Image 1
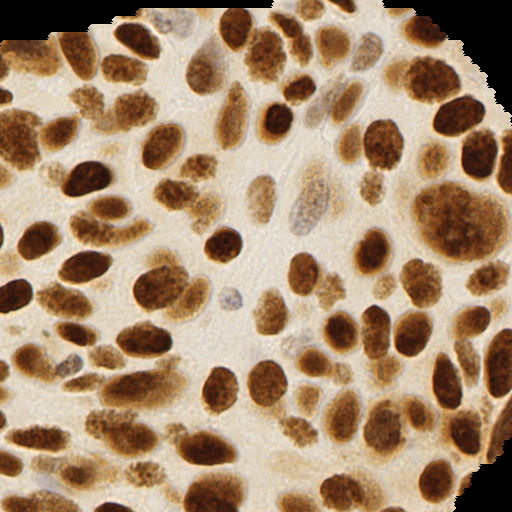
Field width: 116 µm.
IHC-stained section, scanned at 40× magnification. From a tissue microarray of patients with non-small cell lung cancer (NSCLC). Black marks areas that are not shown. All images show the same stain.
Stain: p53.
{"tissue": "tumor"}
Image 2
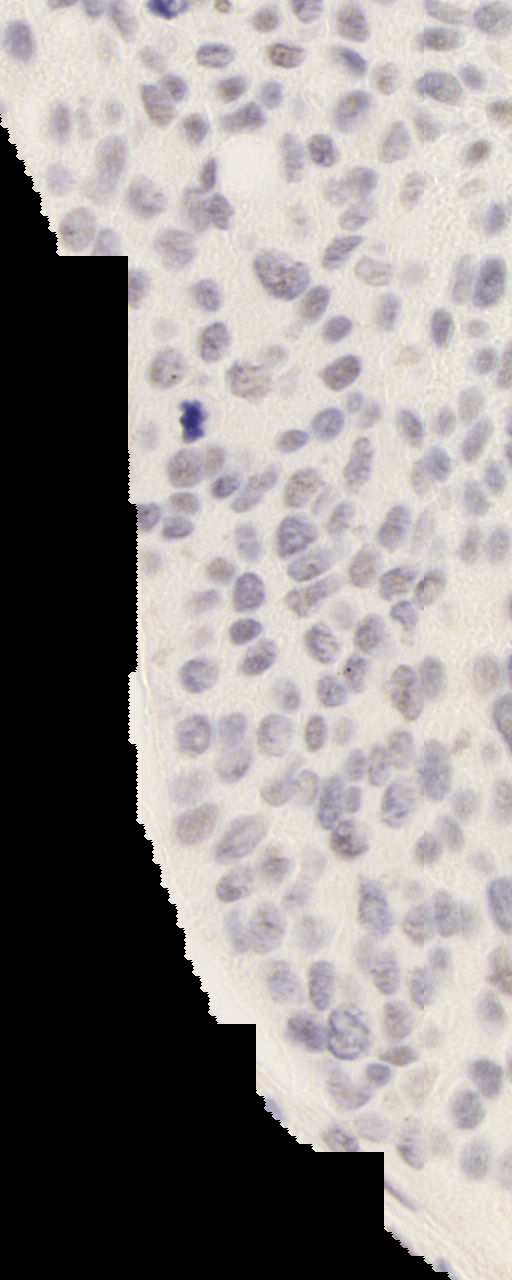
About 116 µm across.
{"tissue": "tumor"}
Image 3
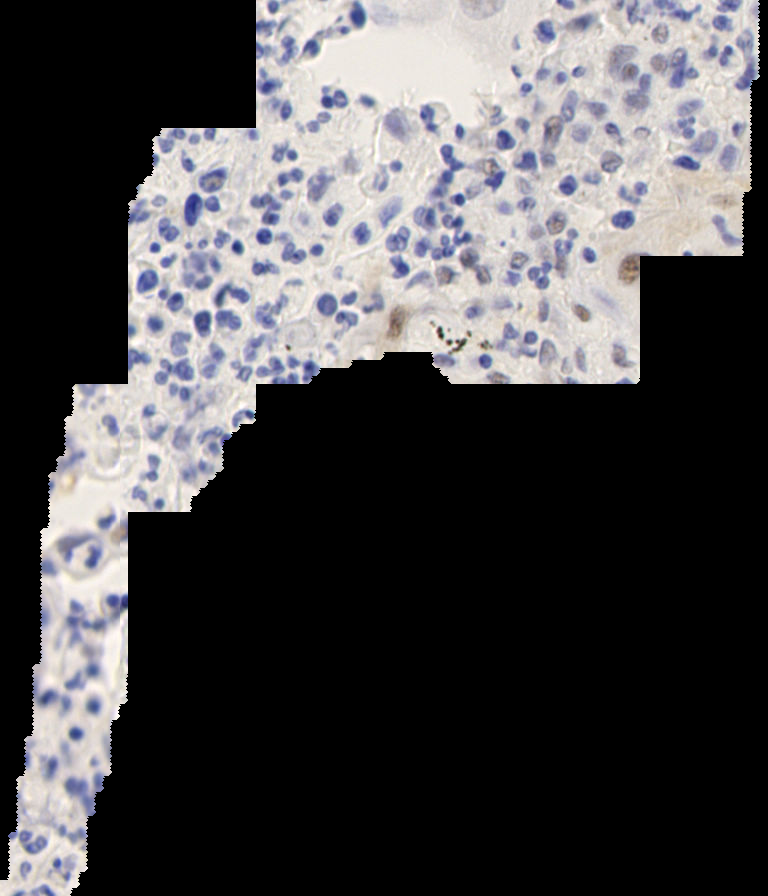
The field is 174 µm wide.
{"tissue": "stroma"}
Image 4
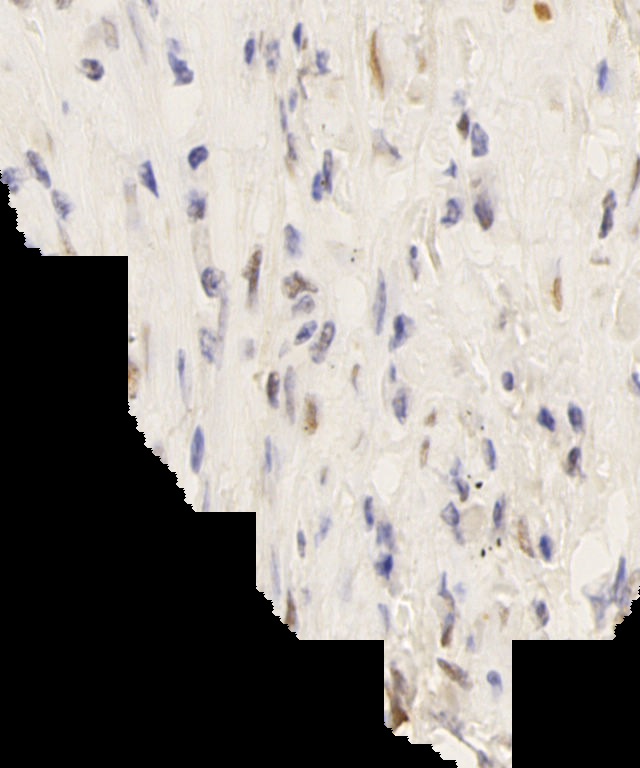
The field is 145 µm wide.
{"tissue": "stroma"}